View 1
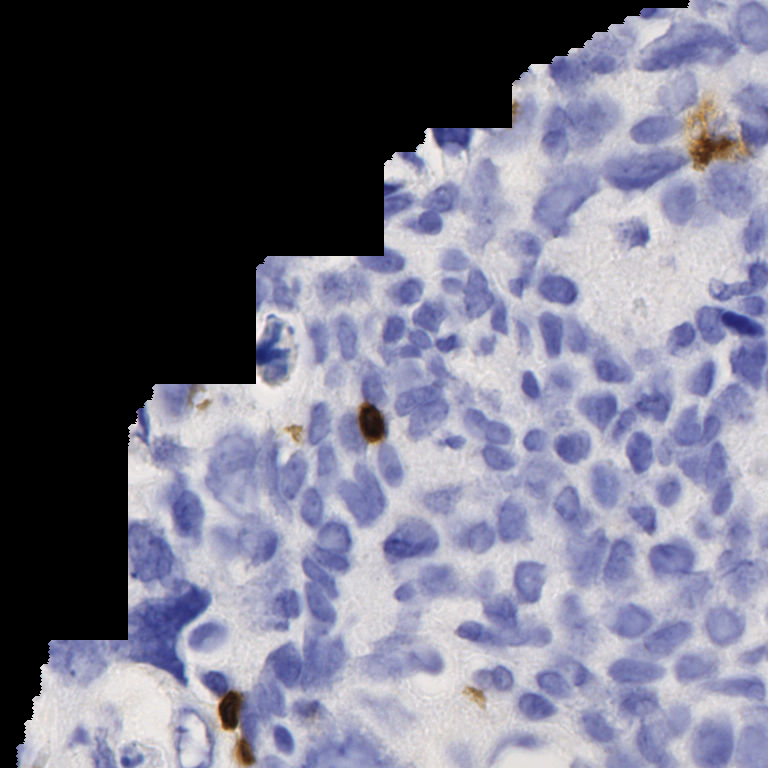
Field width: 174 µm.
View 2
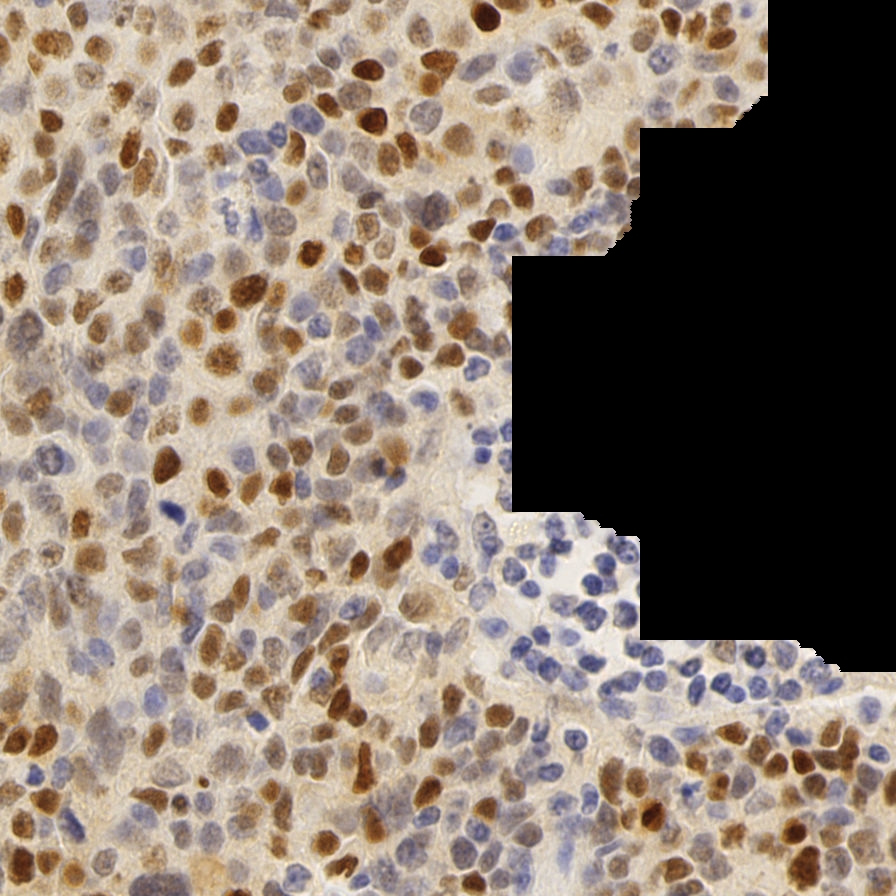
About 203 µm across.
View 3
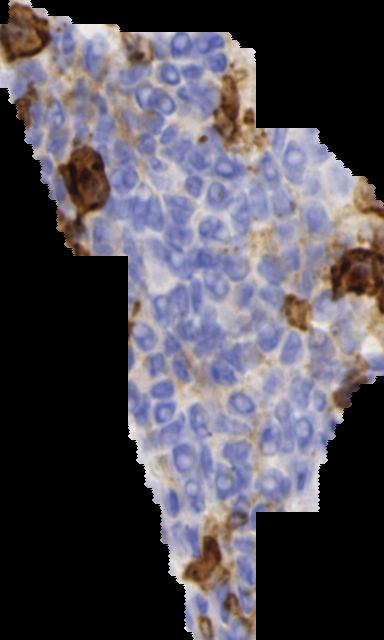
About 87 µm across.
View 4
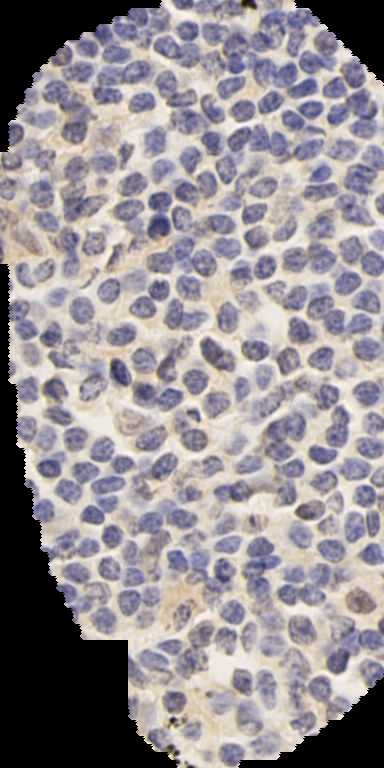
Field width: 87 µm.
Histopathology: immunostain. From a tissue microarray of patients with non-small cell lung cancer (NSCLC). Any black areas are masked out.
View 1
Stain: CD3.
This field shows tumor.
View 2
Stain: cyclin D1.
Tumor.
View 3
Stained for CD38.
The region was marked as immune cells.
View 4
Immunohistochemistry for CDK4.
This field shows immune cells.